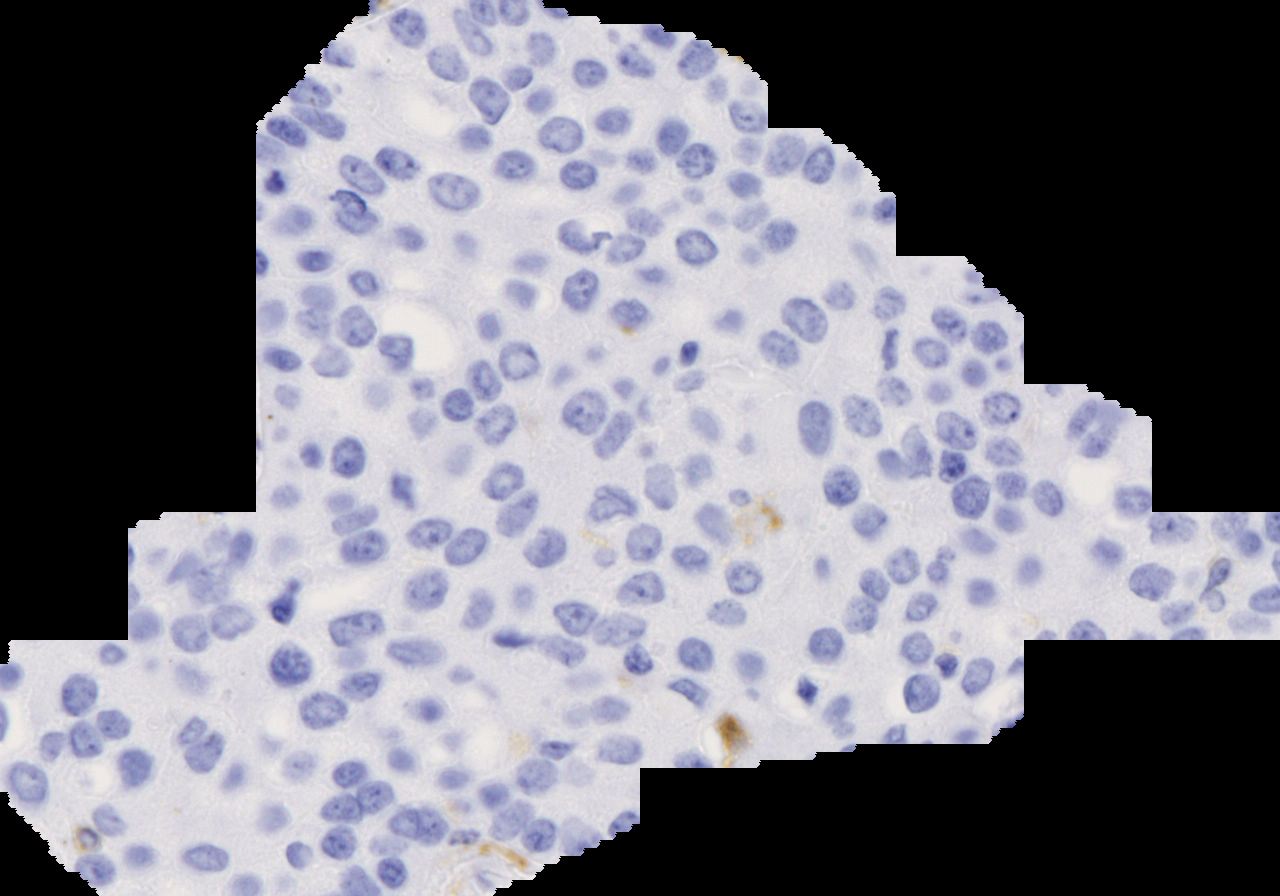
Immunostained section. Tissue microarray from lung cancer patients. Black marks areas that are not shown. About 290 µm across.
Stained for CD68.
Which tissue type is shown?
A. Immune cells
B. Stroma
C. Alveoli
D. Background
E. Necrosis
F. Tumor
F. Tumor